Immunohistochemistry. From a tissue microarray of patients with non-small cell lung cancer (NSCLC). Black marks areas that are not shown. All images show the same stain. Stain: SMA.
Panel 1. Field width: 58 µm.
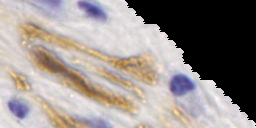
Tissue type: stroma.
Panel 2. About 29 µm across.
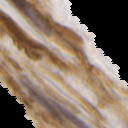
This field shows stroma.